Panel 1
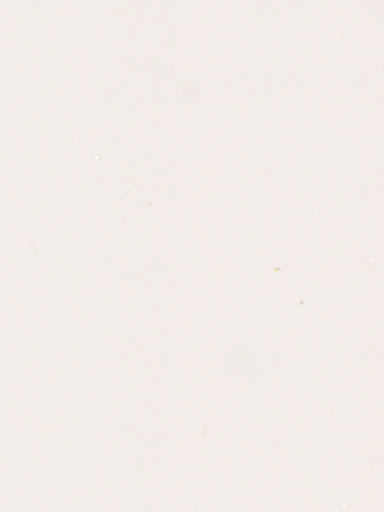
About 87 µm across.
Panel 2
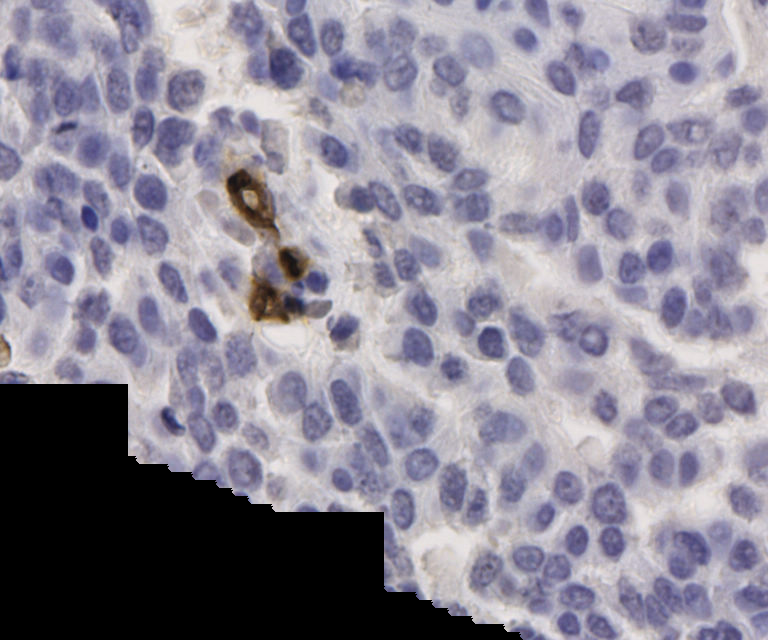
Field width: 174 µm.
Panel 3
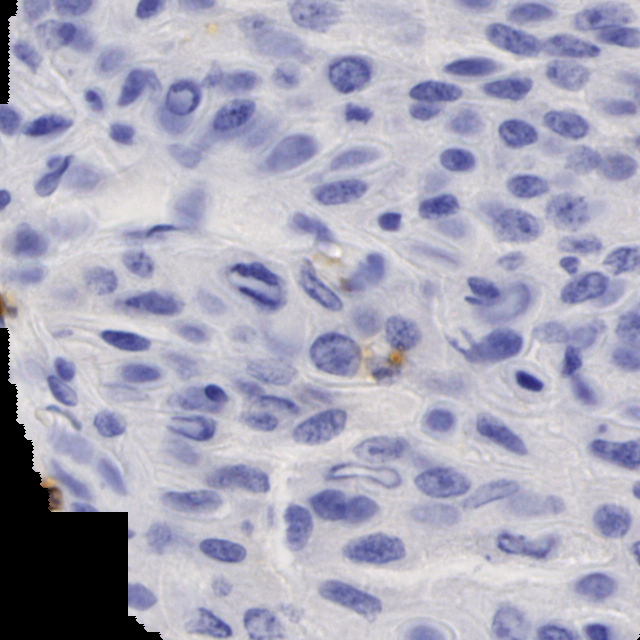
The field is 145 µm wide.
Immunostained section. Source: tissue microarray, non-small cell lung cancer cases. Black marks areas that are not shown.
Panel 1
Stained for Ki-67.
Tissue type: background.
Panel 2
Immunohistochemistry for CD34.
Predominantly tumor cells.
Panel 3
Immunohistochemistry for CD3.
This field shows tumor cells.